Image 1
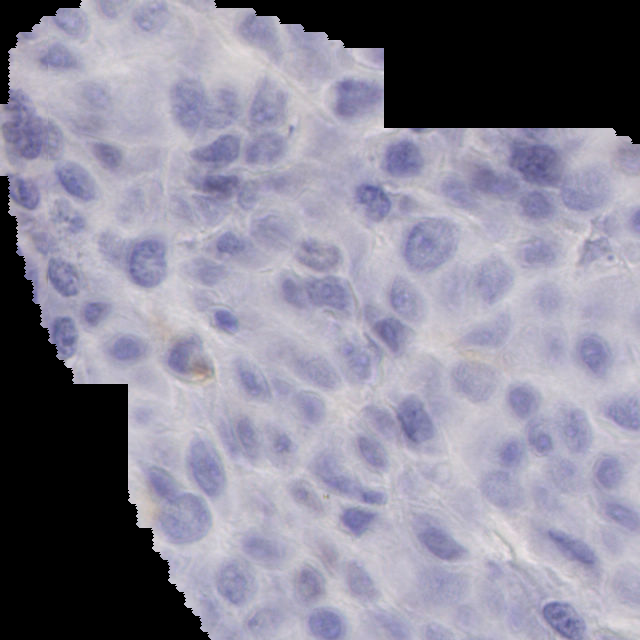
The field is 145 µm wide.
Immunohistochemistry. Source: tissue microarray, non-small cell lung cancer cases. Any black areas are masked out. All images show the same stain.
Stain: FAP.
Tissue type: tumor tissue.
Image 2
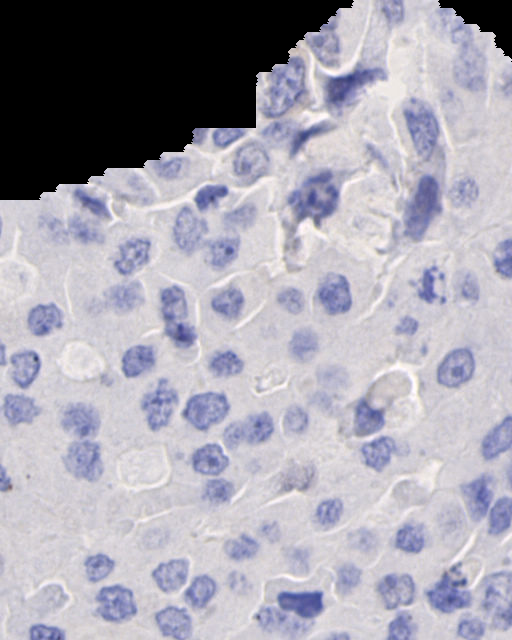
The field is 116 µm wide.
This field shows tumor tissue.